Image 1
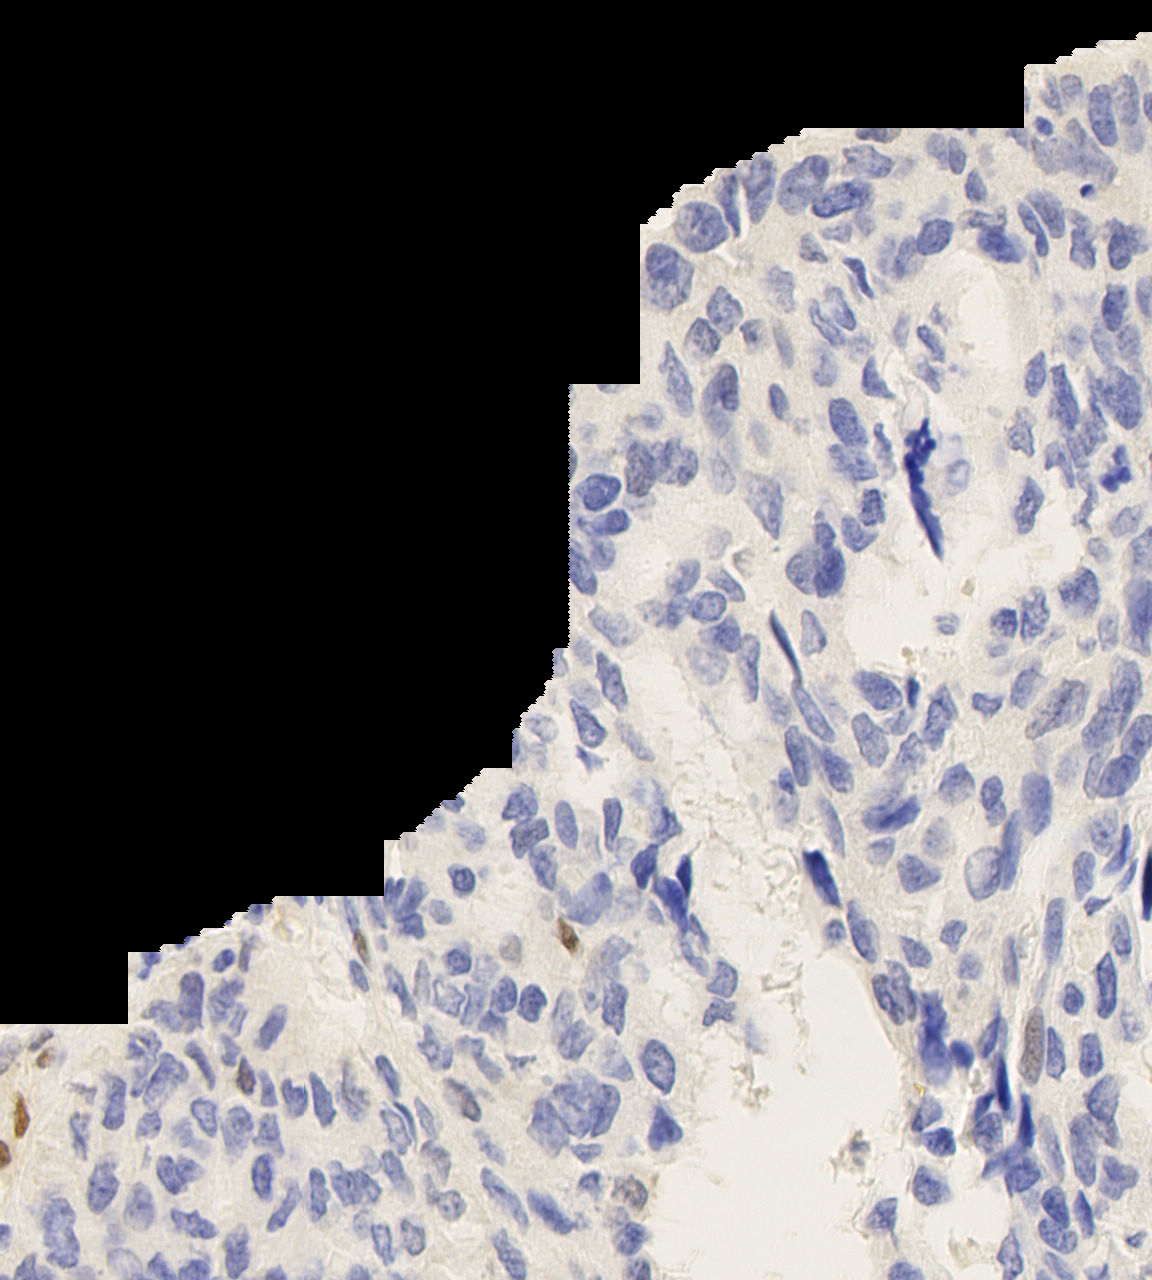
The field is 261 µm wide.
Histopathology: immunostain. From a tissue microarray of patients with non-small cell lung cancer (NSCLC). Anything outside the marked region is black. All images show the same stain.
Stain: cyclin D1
Tissue: tumor
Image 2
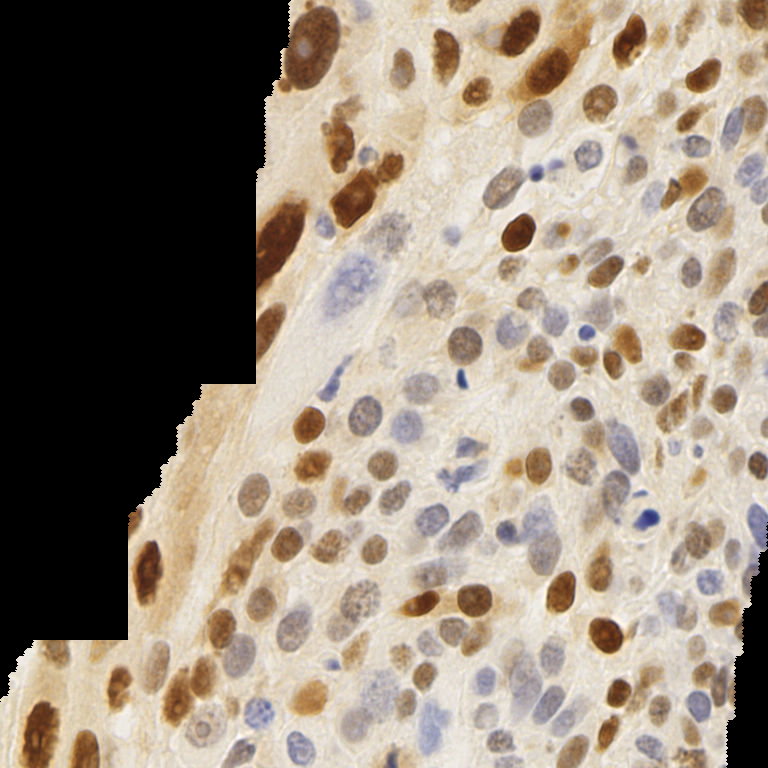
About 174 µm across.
Tissue: tumor
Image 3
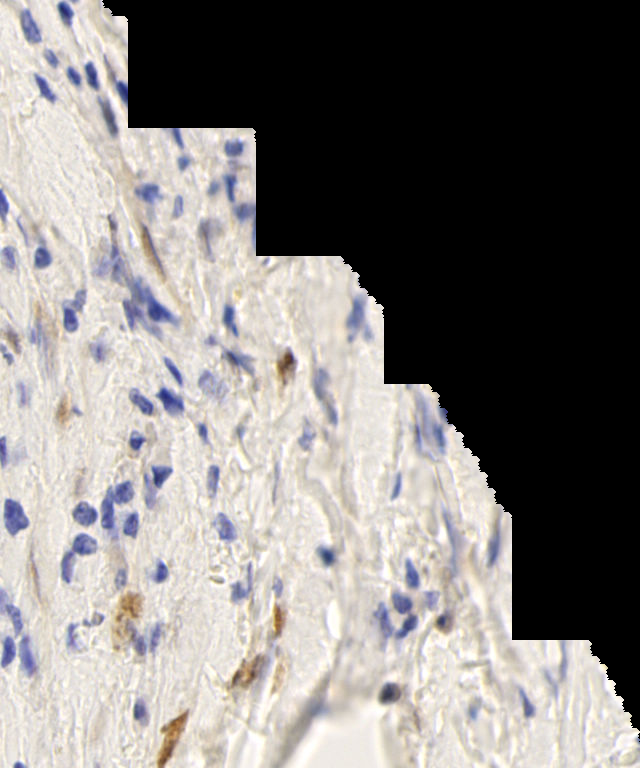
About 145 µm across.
Tissue: stroma